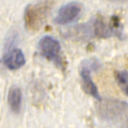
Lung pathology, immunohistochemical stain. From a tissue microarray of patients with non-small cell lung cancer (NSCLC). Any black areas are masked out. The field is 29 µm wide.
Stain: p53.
The region was marked as alveolar tissue.